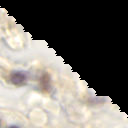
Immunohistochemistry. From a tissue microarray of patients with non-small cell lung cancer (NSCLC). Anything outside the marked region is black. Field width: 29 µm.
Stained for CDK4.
This field shows alveoli.